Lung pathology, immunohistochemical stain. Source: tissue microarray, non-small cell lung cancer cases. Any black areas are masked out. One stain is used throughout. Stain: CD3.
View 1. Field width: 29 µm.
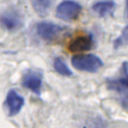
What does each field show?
Alveoli.
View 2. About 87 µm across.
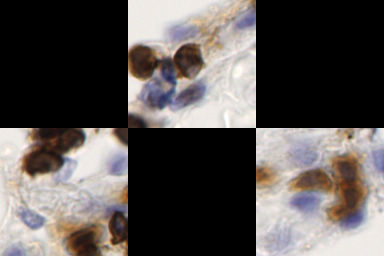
Alveoli.